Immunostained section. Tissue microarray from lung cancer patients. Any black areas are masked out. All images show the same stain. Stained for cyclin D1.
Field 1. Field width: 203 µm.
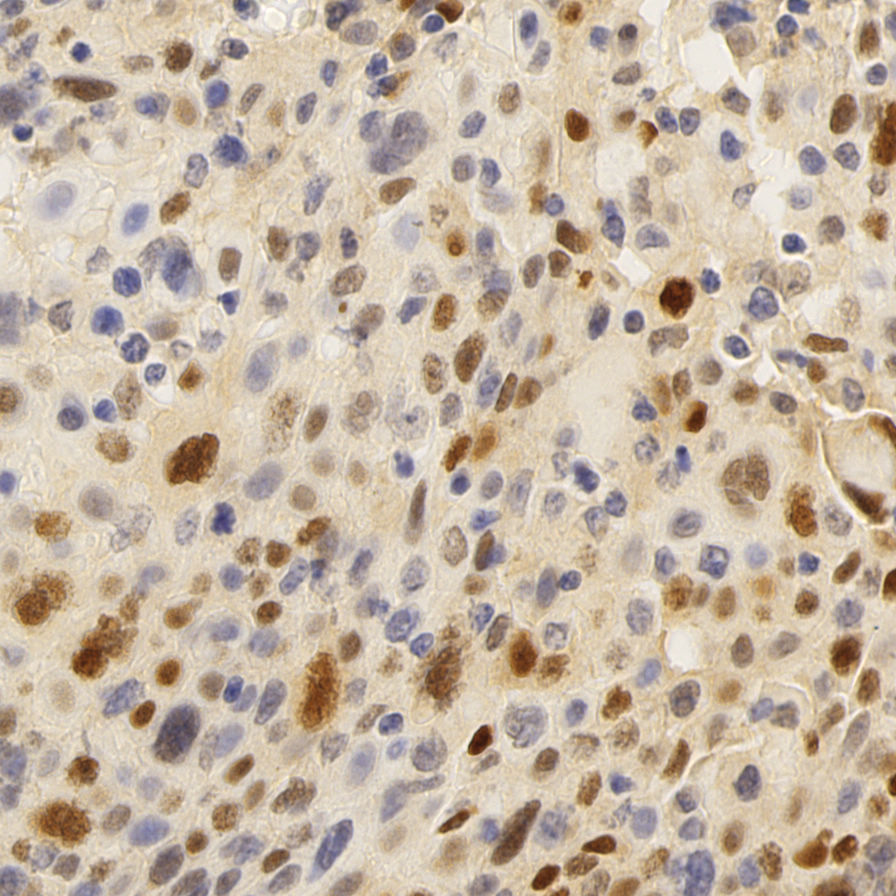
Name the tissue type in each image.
Tumor.
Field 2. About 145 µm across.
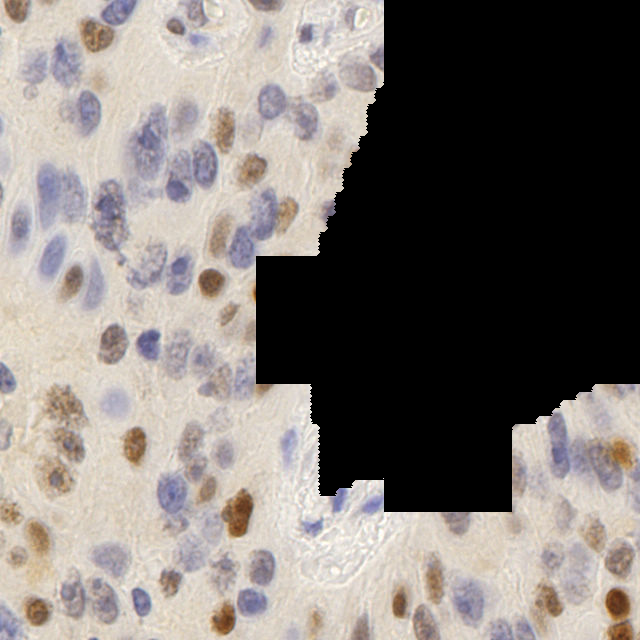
Tumor.